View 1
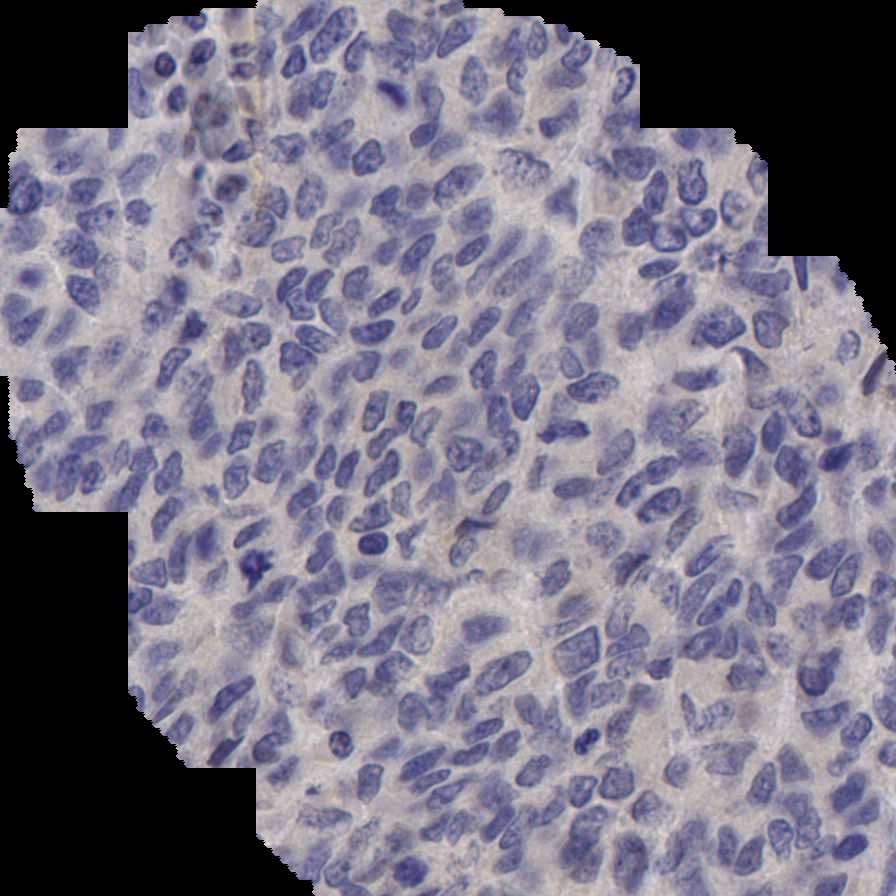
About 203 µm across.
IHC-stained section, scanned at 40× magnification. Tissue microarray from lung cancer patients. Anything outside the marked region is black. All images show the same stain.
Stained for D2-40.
The region was marked as tumor tissue.
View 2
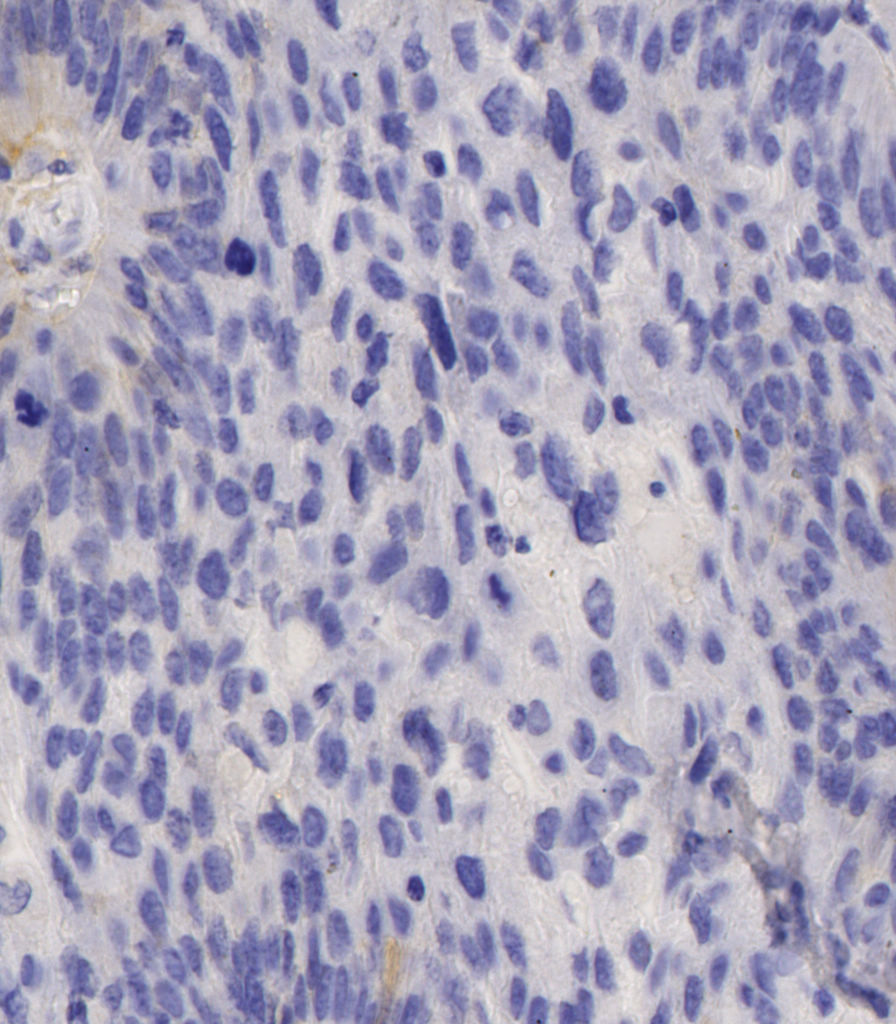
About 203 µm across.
The region was marked as tumor tissue.
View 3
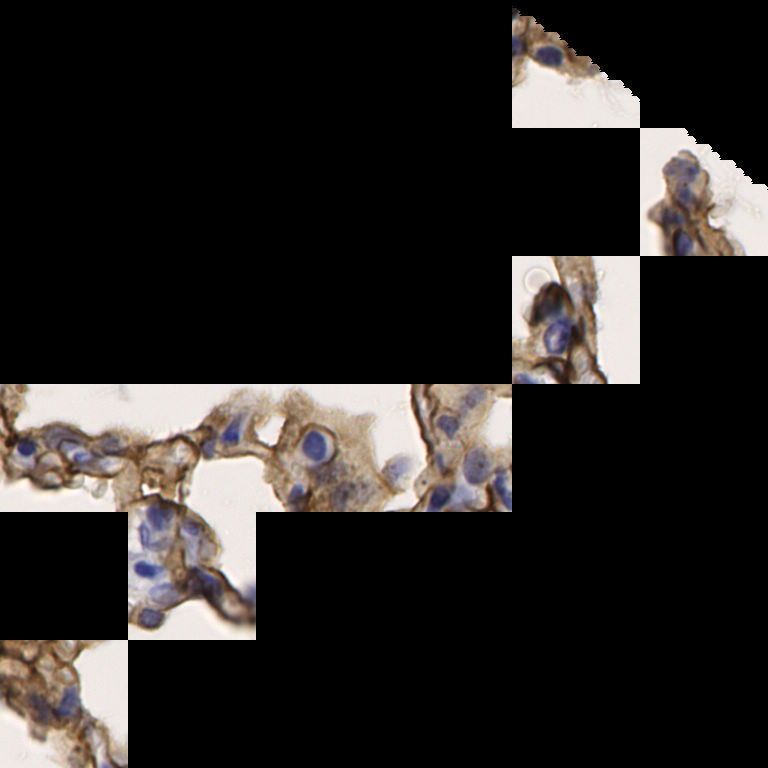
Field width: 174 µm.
Tissue type: alveoli.
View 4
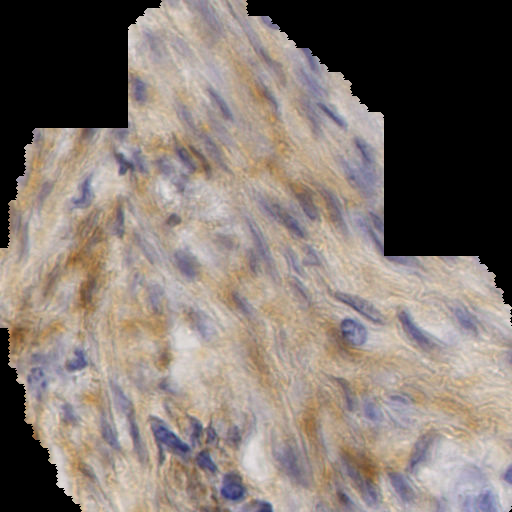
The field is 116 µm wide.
This field shows stroma.